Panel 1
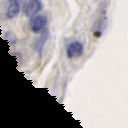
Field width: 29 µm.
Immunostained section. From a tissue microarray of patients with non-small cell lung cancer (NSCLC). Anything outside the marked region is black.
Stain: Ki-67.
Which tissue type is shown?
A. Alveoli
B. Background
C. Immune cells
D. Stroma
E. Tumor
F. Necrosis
A. Alveoli
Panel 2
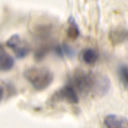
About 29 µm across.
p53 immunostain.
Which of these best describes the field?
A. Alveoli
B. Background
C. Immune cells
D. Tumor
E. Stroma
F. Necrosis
A. Alveoli